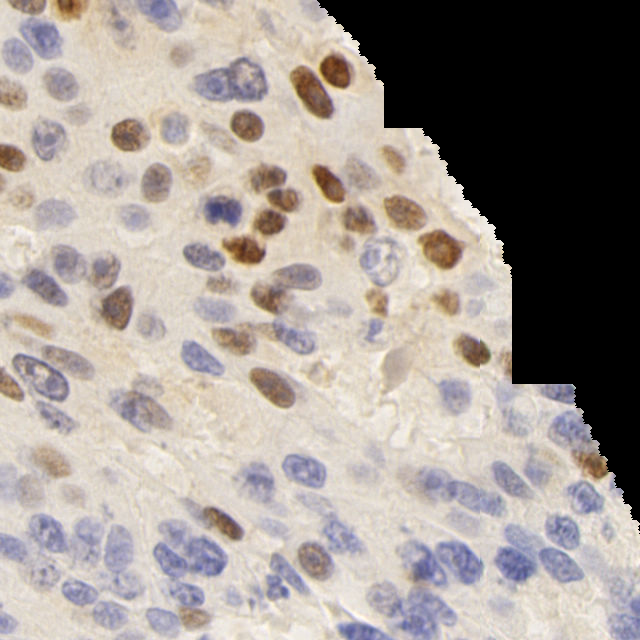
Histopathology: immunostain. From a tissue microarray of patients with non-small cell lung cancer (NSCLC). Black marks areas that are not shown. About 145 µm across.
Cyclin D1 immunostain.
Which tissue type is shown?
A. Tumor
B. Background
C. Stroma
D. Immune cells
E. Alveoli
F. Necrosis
A. Tumor